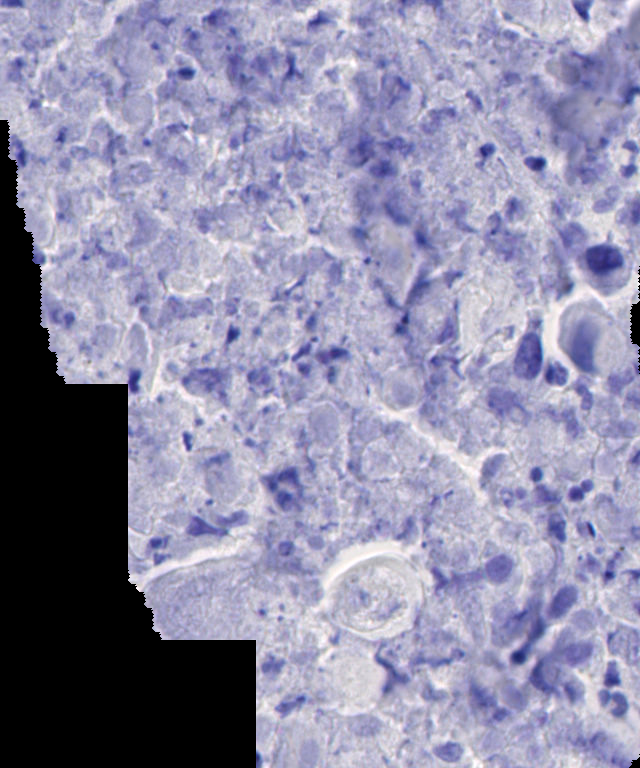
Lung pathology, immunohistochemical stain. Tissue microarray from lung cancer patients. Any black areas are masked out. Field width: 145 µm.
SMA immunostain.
Necrotic tissue.